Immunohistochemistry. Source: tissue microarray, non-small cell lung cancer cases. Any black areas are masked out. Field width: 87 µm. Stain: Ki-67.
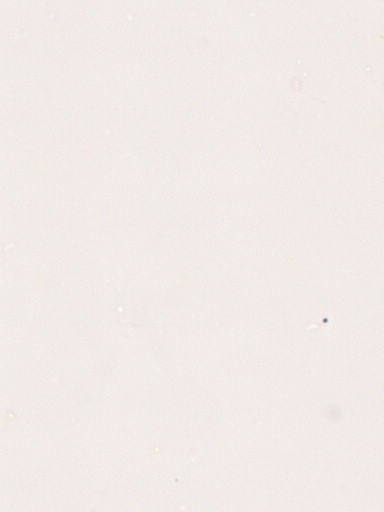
Tissue: background